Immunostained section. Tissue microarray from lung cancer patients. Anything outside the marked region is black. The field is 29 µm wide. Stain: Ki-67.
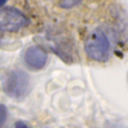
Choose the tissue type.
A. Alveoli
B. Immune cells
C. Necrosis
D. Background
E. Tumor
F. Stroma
A. Alveoli